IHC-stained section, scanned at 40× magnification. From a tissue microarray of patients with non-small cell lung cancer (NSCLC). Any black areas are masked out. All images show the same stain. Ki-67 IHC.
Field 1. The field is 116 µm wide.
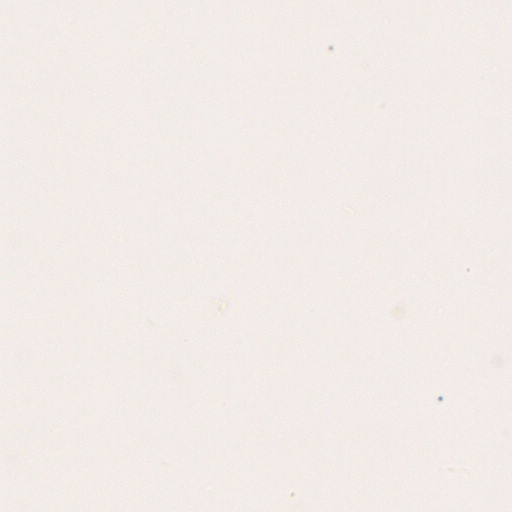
Background.
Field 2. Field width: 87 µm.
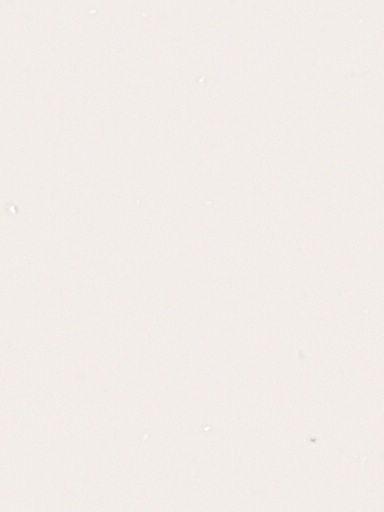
Labeled "background".